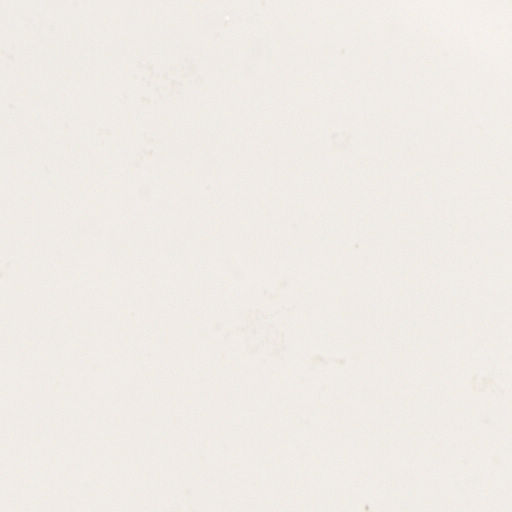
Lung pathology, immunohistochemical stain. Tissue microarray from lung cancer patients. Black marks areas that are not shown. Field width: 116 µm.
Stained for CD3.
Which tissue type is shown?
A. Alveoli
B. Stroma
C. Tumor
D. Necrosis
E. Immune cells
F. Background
F. Background